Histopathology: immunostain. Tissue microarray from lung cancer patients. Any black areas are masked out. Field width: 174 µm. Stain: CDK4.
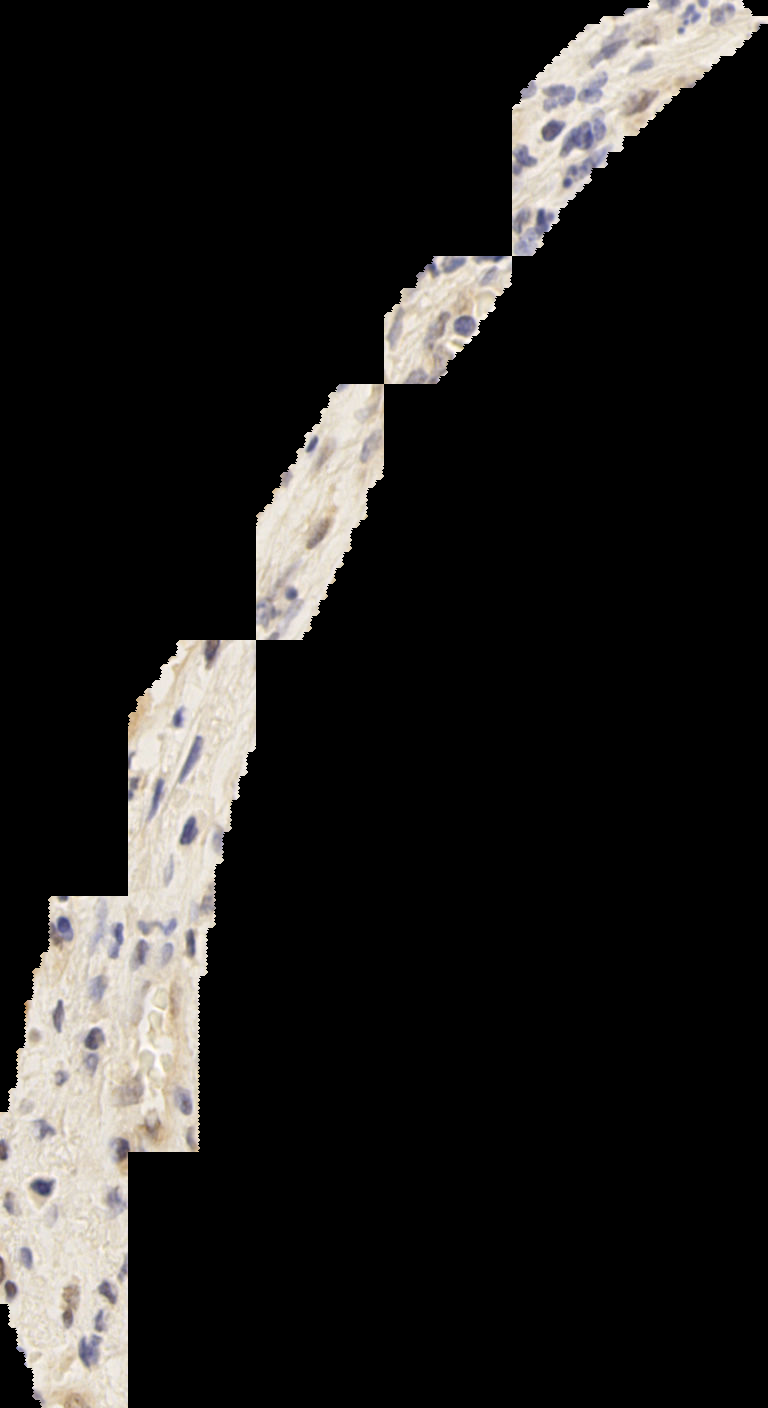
Stromal tissue.